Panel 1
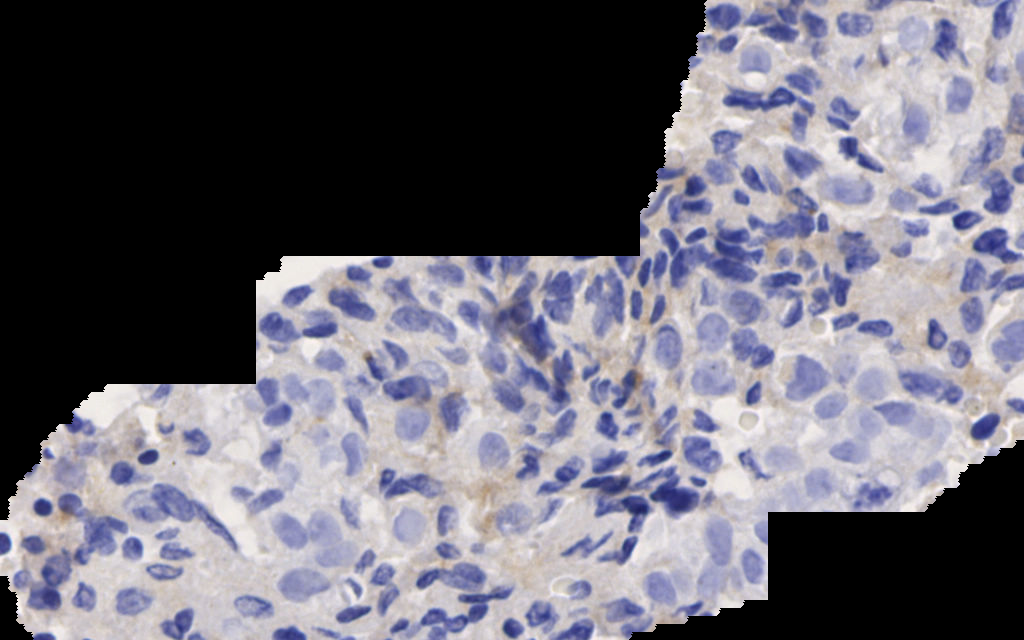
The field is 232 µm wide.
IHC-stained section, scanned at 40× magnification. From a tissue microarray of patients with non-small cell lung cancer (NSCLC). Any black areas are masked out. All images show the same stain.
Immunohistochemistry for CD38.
Tissue type: tumor cells.
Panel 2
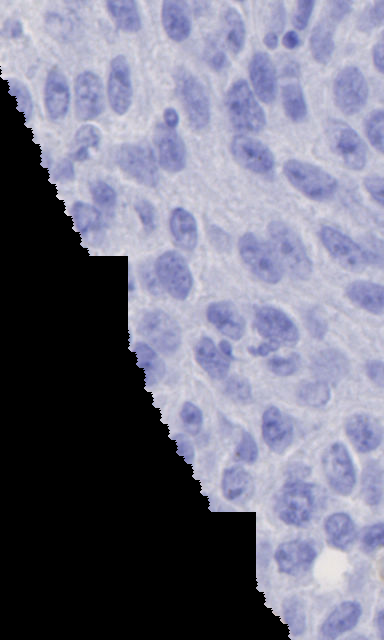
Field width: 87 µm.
The region was marked as tumor cells.
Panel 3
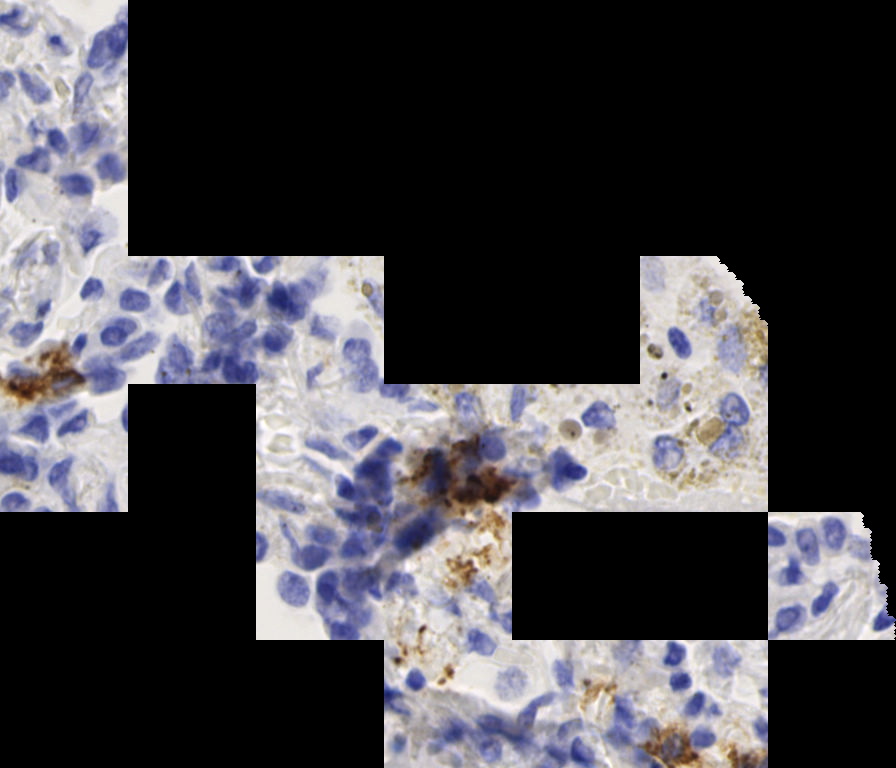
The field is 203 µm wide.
The region was marked as alveoli.